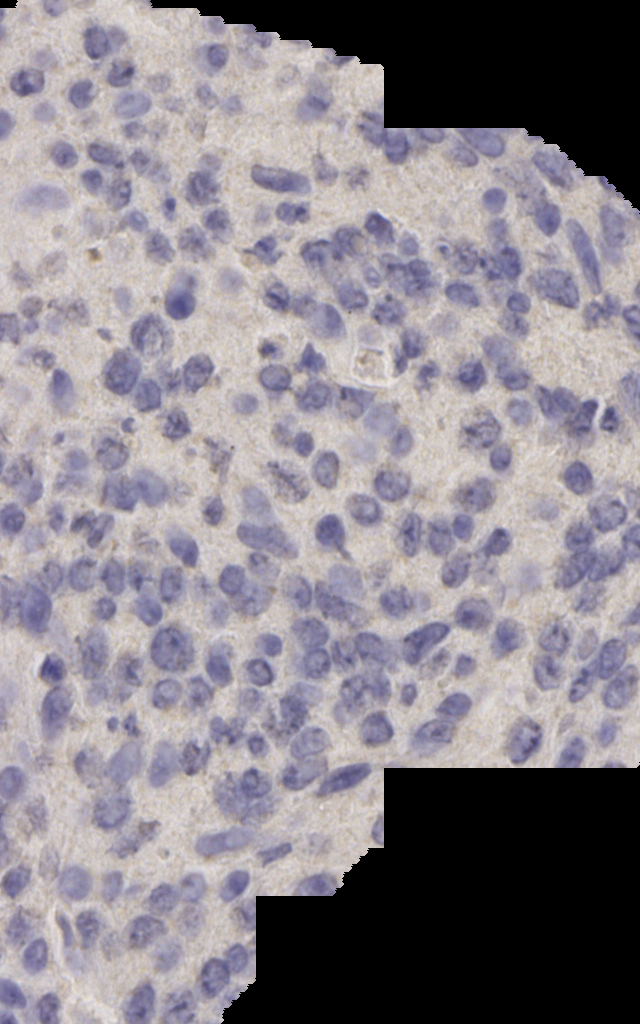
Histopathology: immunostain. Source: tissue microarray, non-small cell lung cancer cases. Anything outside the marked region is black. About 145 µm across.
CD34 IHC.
{"tissue": "tumor"}